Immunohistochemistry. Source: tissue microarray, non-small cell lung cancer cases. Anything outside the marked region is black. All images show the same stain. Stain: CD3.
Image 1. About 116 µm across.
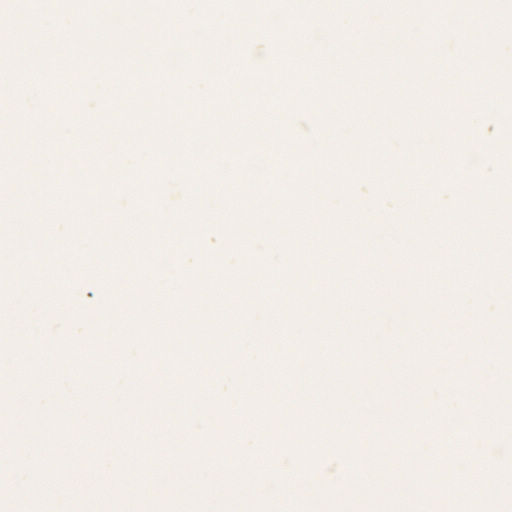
Tissue type: background.
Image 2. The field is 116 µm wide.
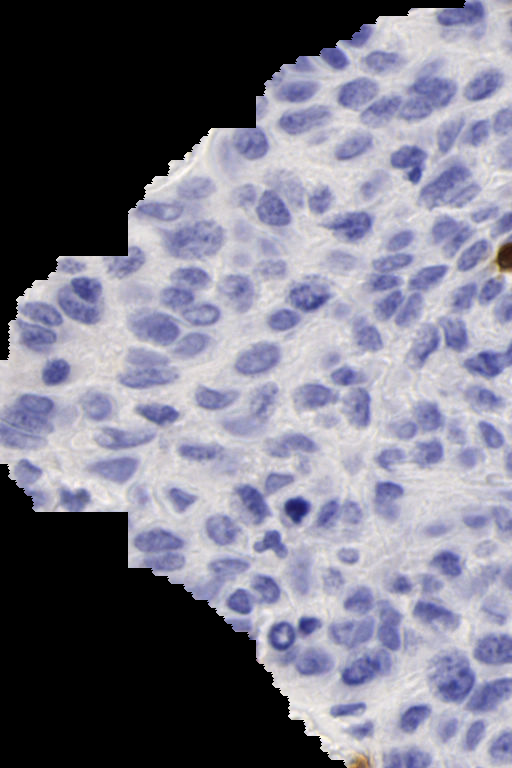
The region was marked as tumor.
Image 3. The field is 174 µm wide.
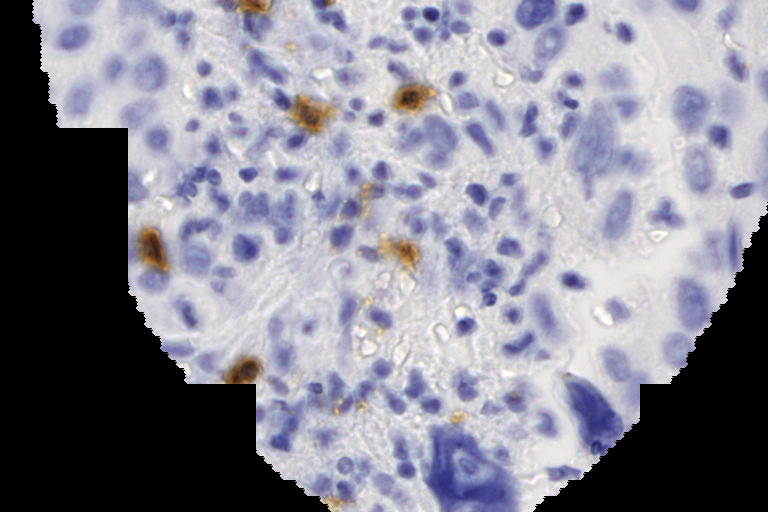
The field consists mainly of tumor.